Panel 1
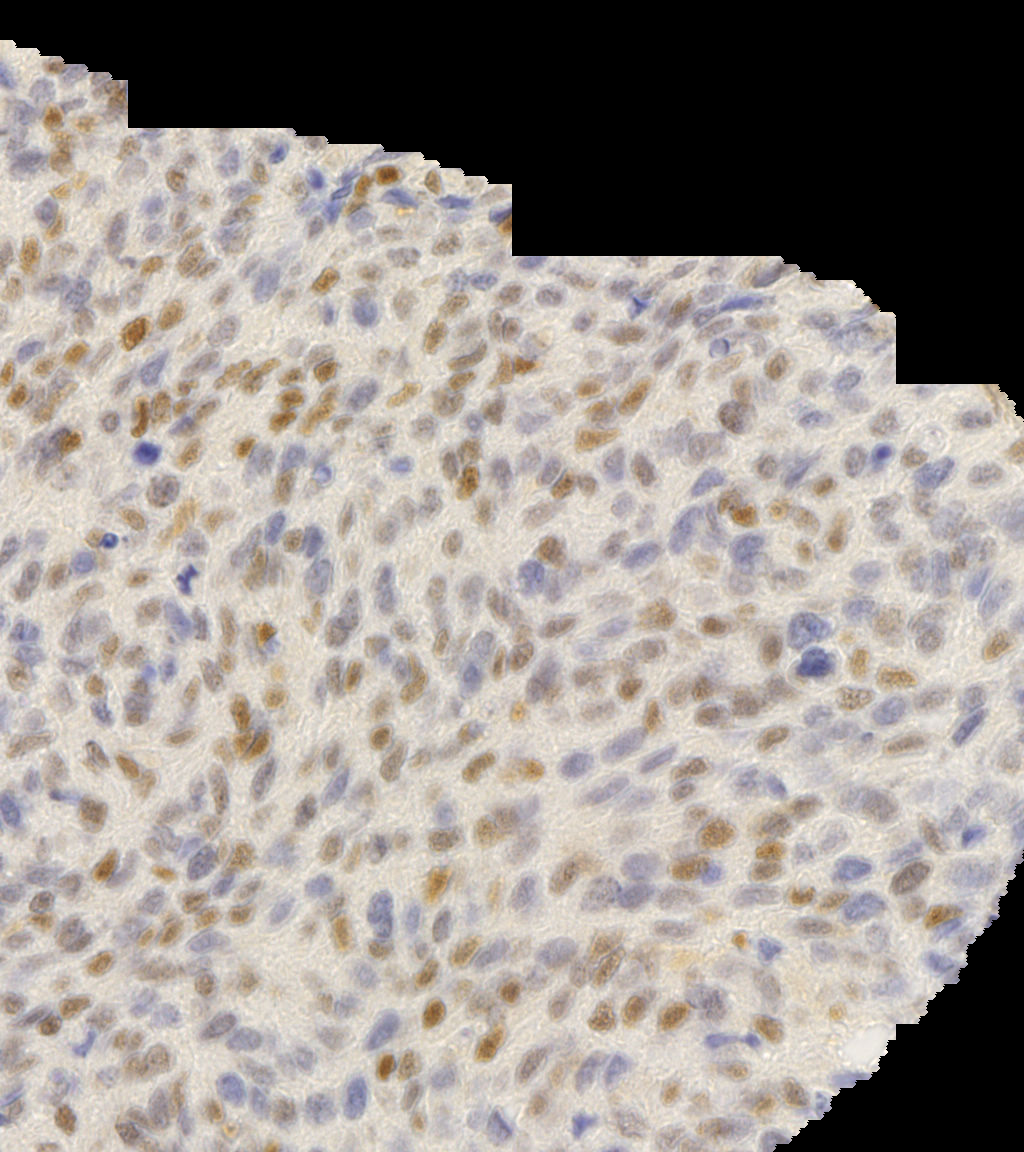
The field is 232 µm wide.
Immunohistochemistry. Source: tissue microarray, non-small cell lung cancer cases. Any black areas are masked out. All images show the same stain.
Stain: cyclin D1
Tissue: tumor
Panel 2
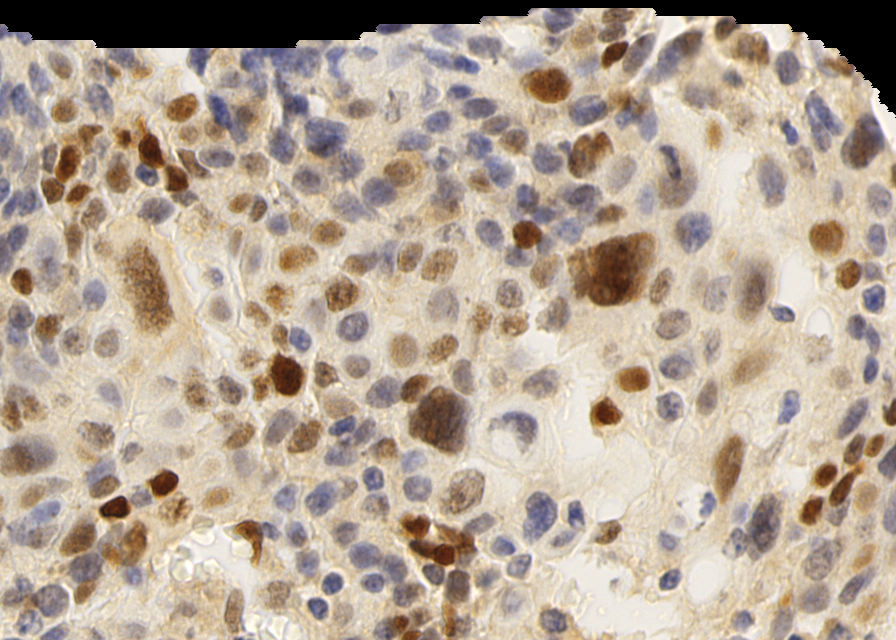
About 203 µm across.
Tissue: tumor
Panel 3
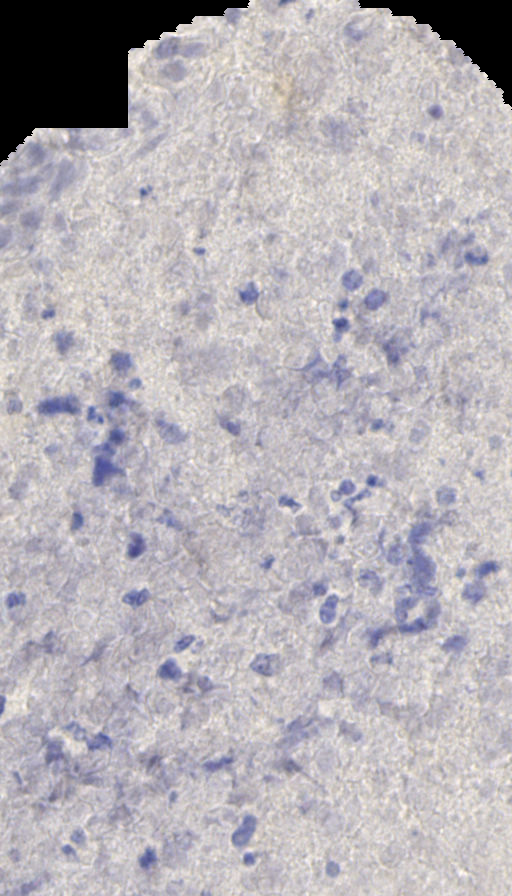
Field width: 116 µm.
Tissue: necrosis
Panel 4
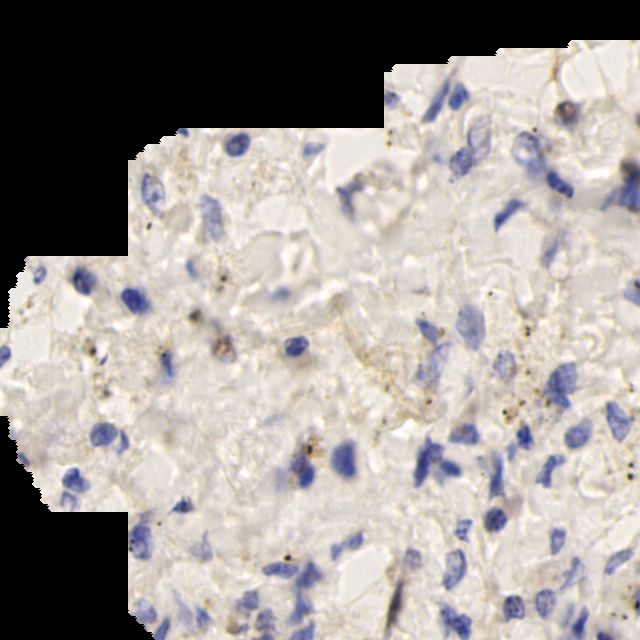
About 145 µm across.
Tissue: stroma